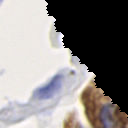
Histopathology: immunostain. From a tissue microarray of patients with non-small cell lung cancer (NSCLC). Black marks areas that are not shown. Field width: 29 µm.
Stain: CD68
Tissue: alveoli